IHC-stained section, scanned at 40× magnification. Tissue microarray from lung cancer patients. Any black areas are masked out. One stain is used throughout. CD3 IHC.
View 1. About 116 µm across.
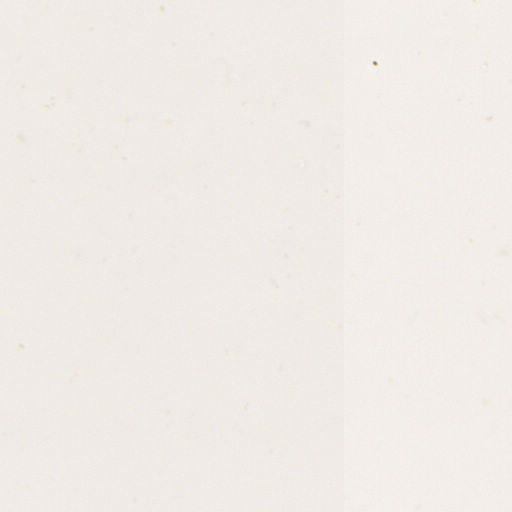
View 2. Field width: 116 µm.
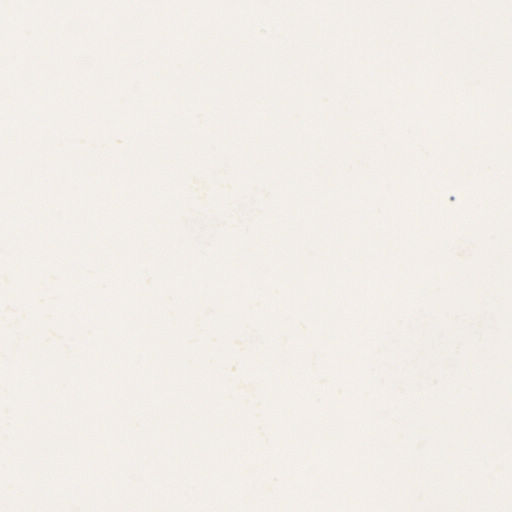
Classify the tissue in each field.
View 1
Background.
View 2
Background.